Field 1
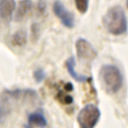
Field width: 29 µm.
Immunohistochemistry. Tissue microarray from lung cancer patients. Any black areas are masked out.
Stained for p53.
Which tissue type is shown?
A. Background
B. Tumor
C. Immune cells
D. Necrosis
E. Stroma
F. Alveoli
F. Alveoli
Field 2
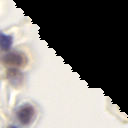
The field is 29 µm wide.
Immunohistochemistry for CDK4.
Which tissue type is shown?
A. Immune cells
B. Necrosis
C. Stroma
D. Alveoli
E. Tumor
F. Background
D. Alveoli